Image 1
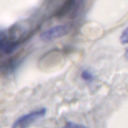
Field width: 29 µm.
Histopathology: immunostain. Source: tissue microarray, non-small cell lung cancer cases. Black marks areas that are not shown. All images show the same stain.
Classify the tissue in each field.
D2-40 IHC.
Alveolar tissue.
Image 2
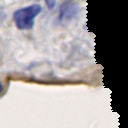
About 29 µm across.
Alveolar tissue.
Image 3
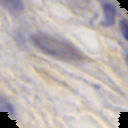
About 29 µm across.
Stromal tissue.